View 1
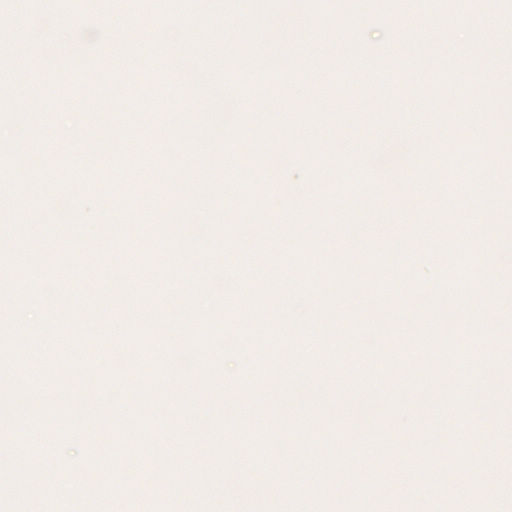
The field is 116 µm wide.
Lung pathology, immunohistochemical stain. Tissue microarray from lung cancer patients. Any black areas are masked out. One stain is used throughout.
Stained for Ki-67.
Labeled "background".
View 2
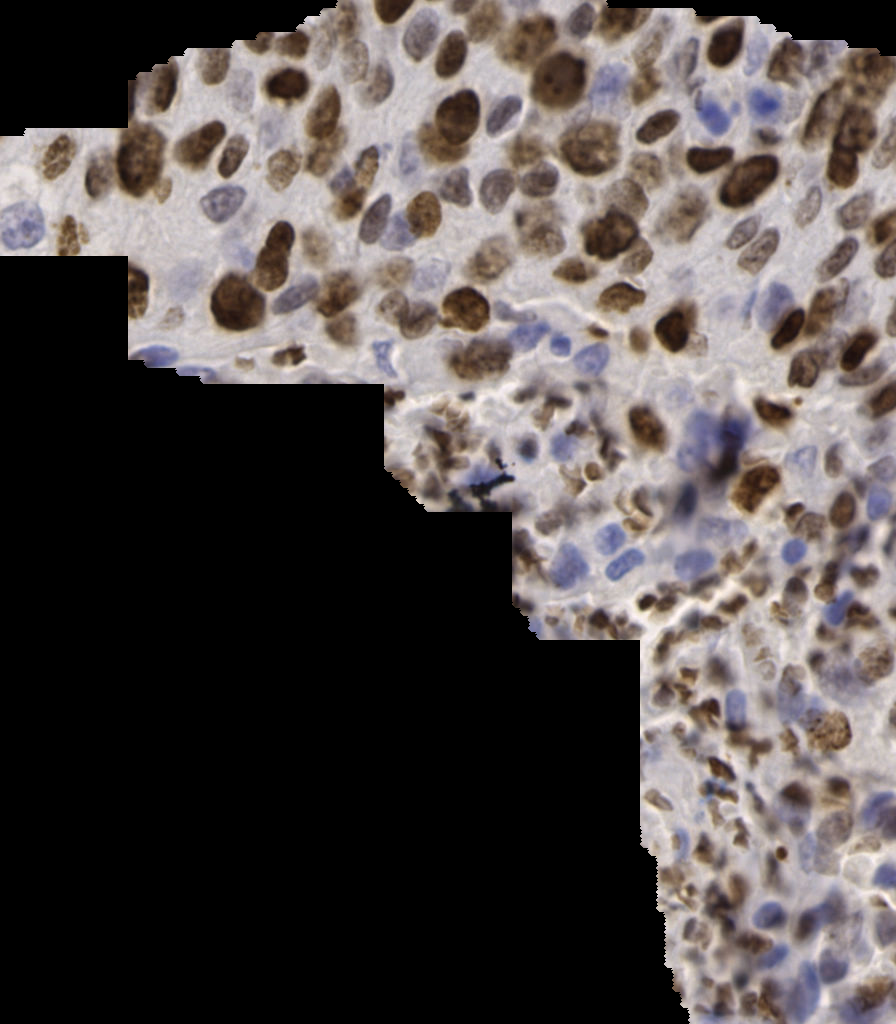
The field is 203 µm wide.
Predominantly tumor cells.